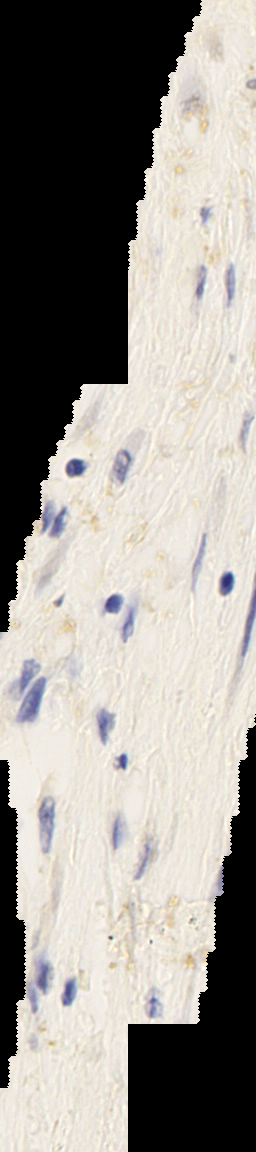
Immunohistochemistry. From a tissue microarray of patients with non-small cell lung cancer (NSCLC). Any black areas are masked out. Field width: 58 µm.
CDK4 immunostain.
Tissue type: stroma.